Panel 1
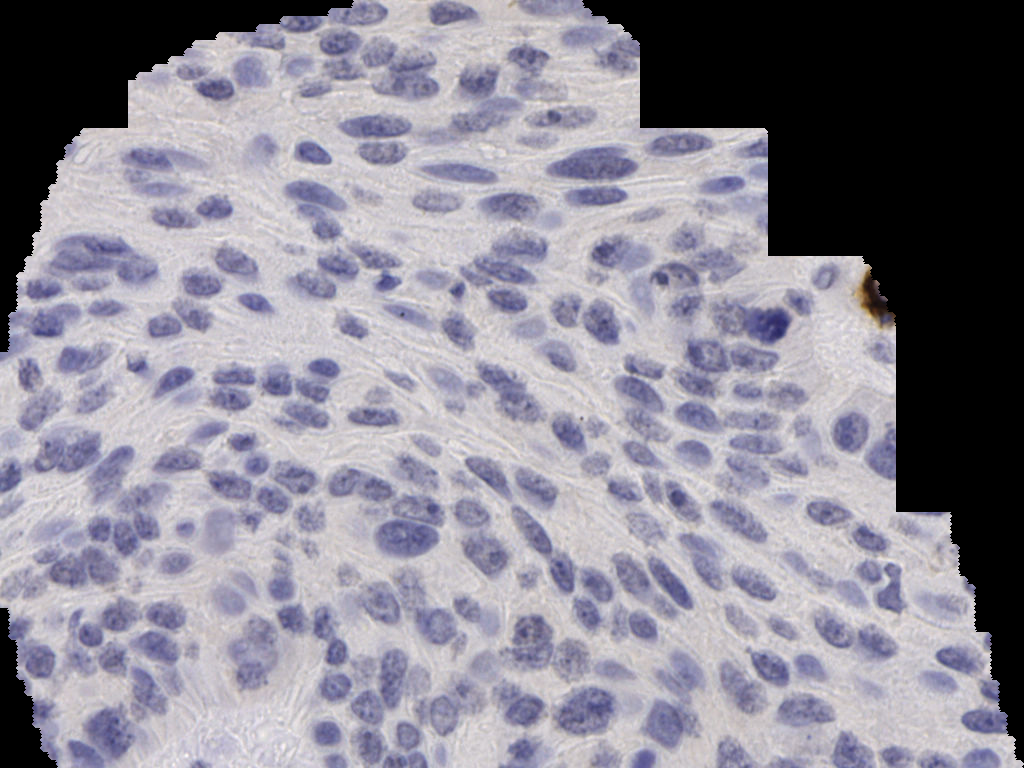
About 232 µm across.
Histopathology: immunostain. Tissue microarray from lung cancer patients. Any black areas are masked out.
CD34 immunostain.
{"tissue": "tumor"}
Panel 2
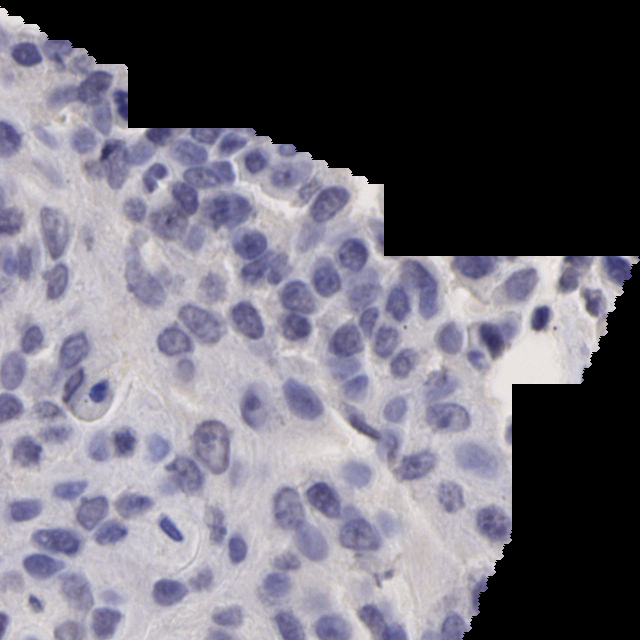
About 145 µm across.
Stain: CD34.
{"tissue": "tumor"}